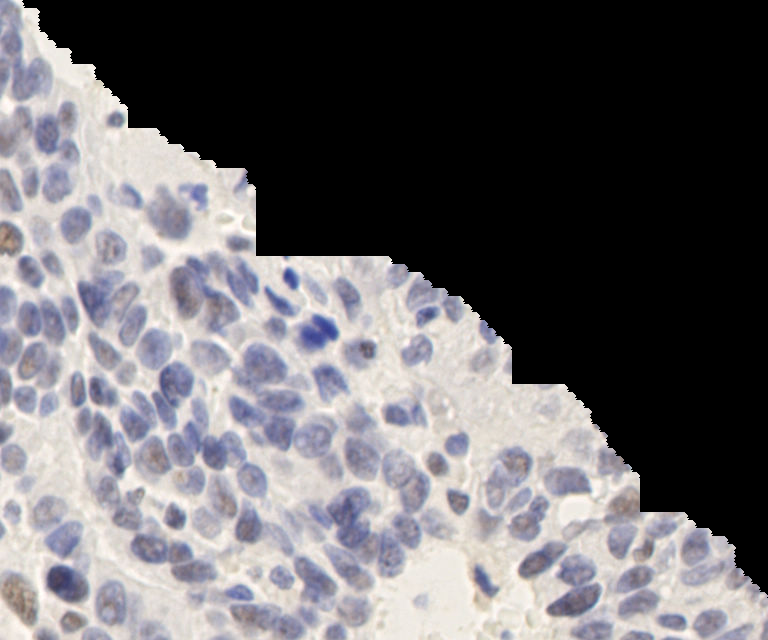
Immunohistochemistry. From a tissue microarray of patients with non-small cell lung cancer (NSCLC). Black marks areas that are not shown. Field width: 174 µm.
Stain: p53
Tissue: tumor